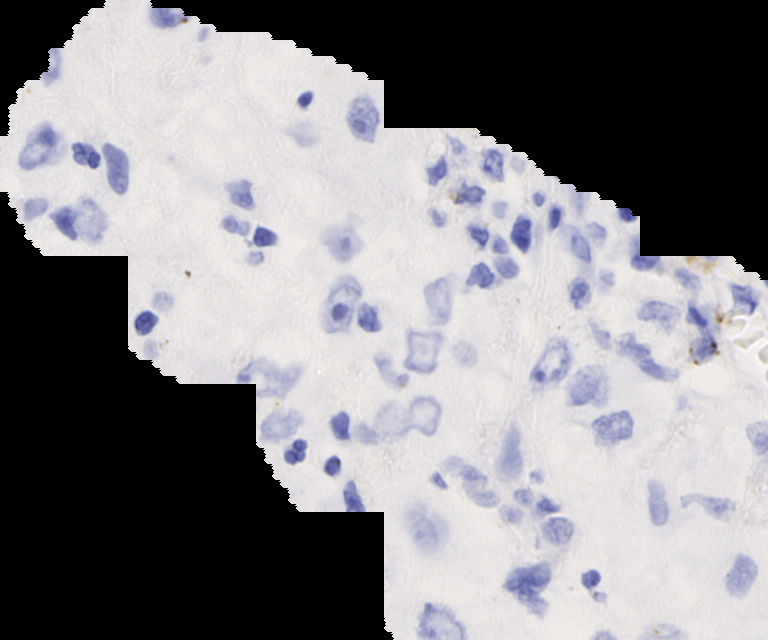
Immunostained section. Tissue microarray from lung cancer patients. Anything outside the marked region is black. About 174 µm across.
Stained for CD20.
{"tissue": "tumor"}